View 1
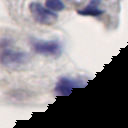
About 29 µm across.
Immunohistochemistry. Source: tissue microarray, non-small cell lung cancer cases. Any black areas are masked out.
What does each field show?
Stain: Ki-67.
Alveoli.
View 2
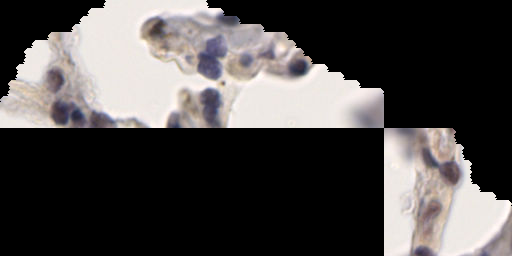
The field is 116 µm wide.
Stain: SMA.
Alveoli.